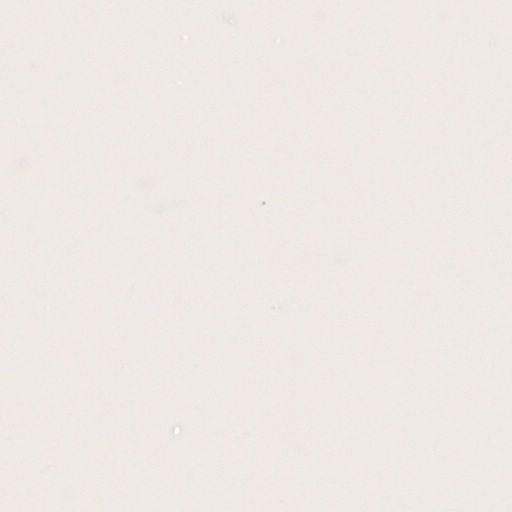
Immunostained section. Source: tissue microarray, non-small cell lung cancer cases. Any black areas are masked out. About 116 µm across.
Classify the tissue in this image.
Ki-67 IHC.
Background.